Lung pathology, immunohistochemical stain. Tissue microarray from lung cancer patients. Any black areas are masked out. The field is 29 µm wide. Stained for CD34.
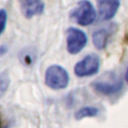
Tissue: alveoli